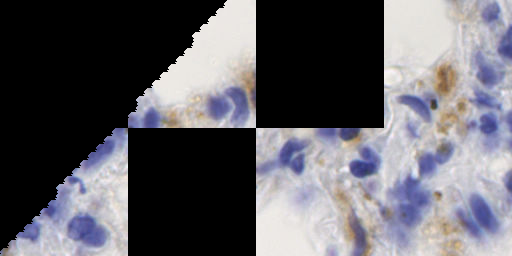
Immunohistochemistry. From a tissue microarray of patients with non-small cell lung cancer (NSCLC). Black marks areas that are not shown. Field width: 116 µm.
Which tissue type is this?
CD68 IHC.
Alveoli.